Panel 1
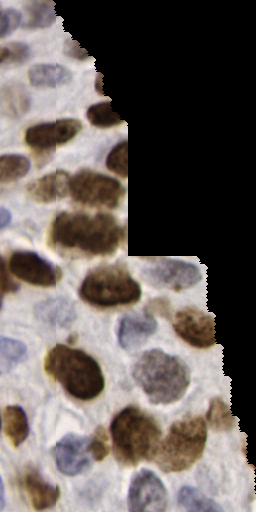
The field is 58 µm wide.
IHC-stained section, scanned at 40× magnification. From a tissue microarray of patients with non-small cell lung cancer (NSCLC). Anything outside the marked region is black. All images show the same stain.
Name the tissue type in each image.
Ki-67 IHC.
Tumor cells.
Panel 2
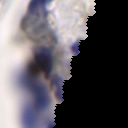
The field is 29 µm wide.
Alveoli.
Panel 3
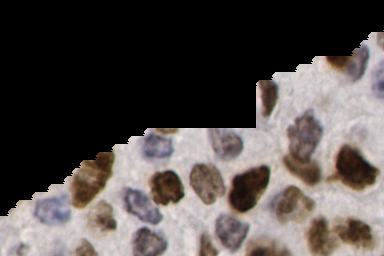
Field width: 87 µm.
Tumor cells.
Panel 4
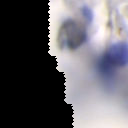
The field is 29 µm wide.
Alveoli.
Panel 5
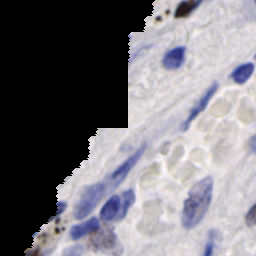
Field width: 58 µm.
Stromal tissue.
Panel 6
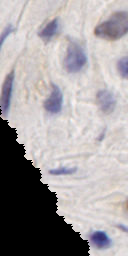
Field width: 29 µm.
Stromal tissue.